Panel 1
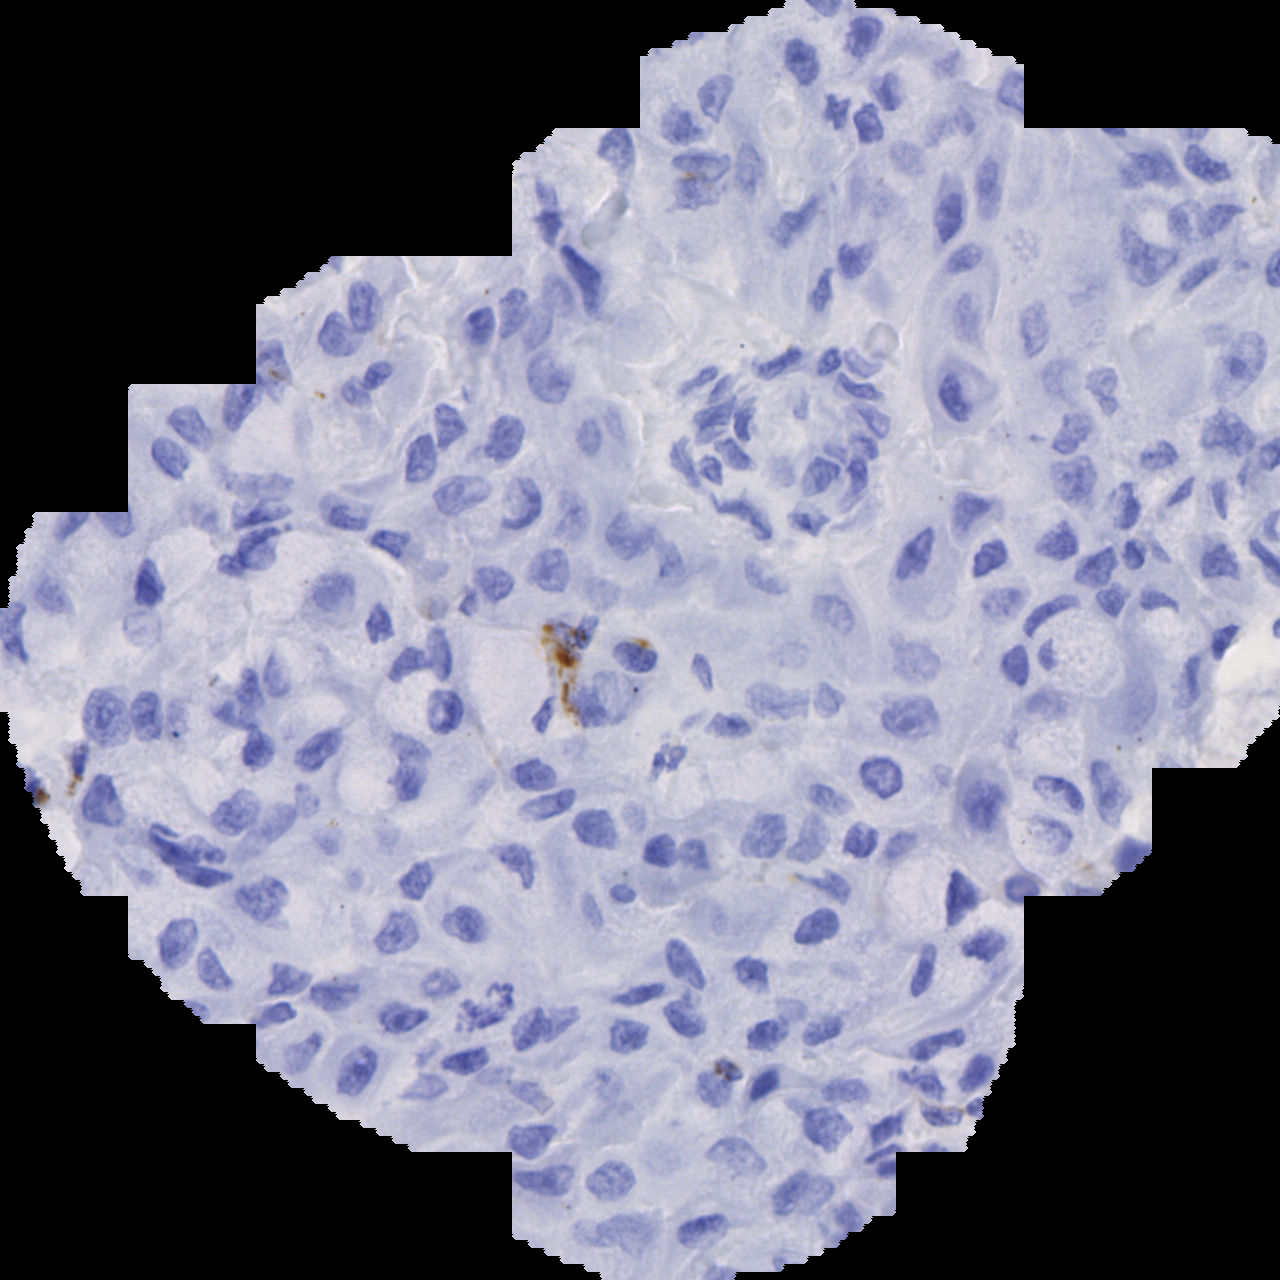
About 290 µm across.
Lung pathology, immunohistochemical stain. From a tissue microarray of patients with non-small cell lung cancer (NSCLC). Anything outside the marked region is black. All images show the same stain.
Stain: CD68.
{"tissue": "tumor"}
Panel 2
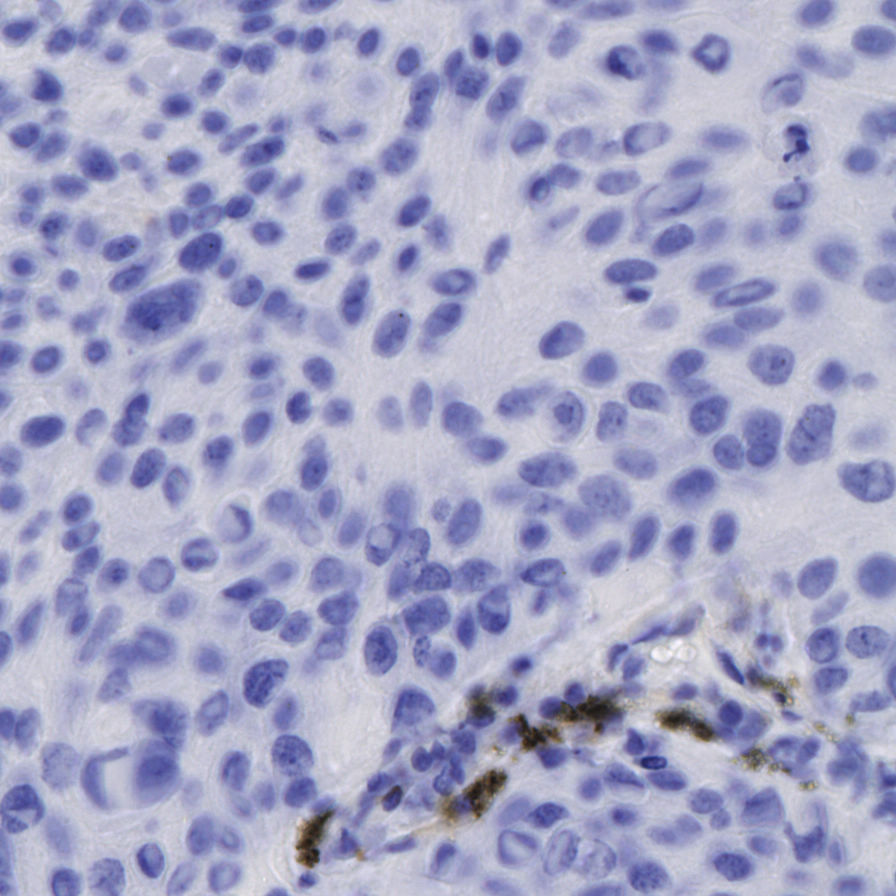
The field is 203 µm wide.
{"tissue": "tumor"}